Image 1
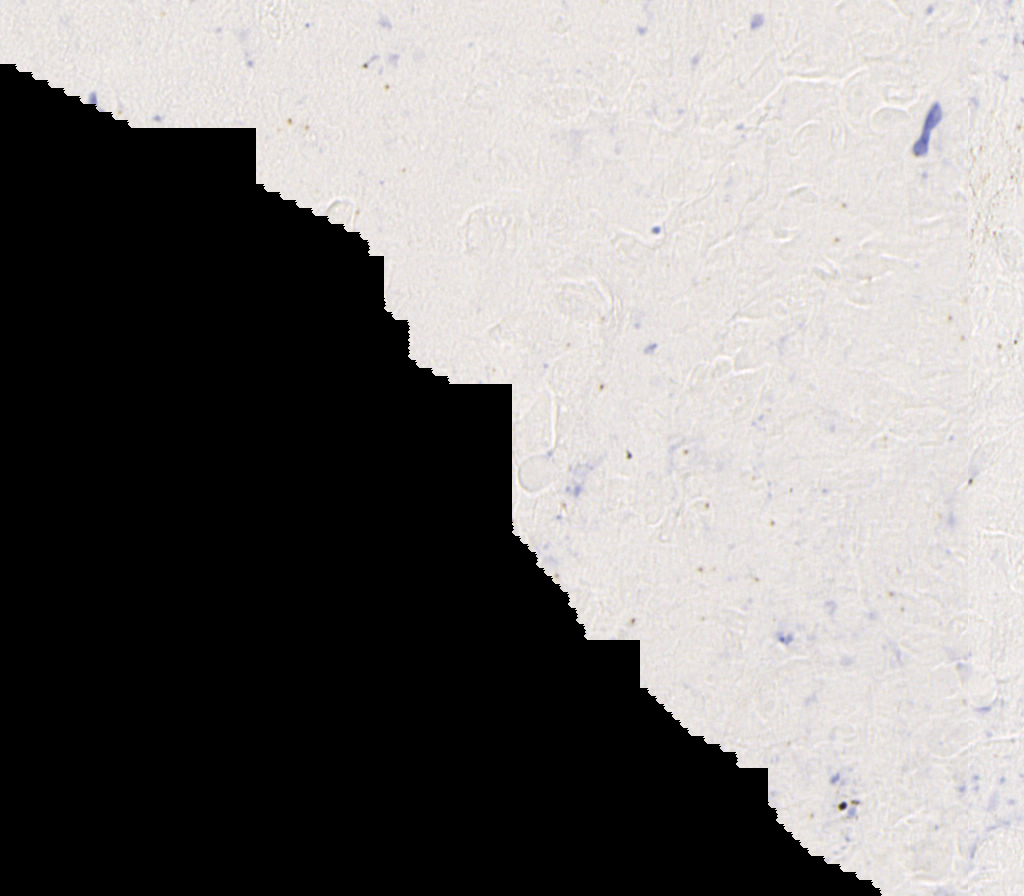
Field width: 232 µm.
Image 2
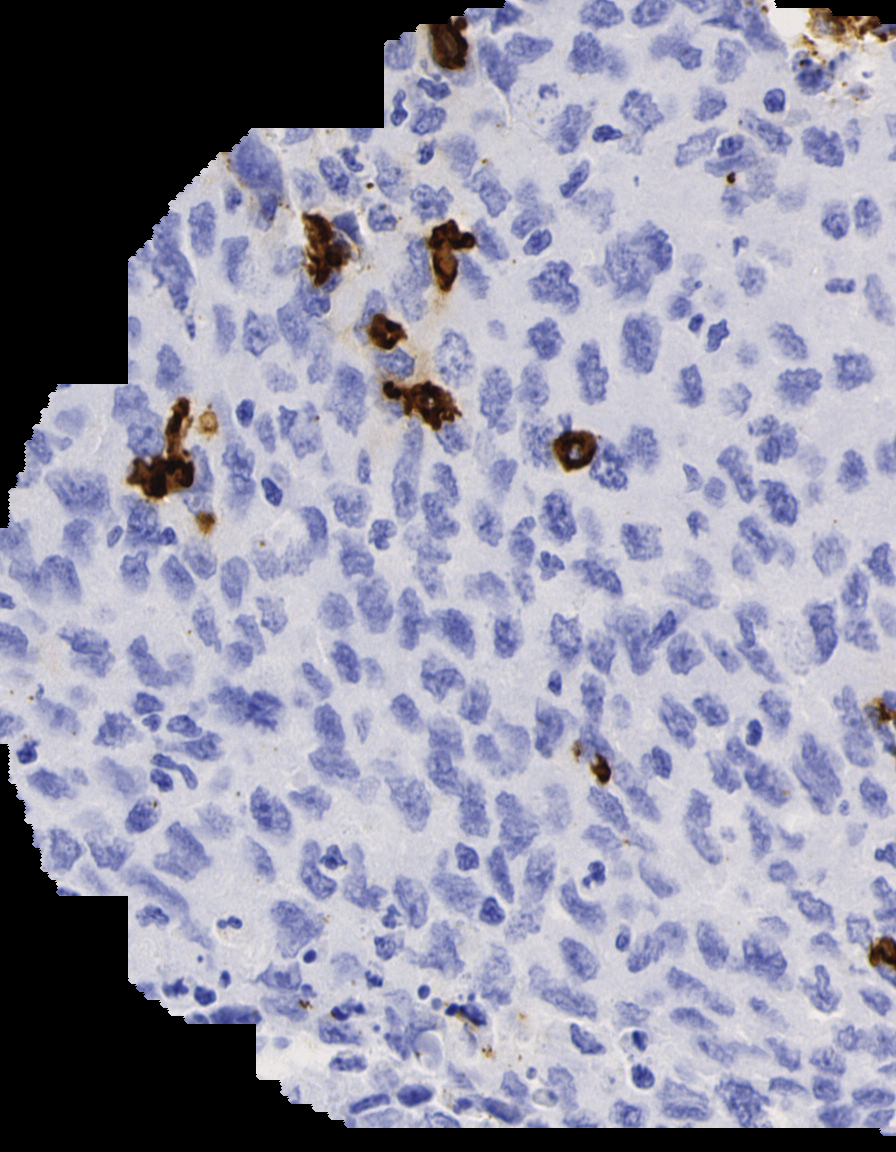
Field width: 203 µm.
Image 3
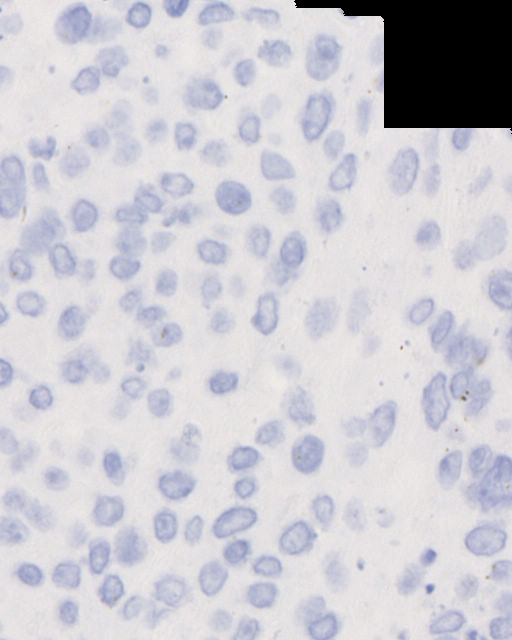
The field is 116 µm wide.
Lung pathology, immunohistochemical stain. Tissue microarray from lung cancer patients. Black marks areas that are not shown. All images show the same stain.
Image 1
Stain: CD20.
The region was marked as necrosis.
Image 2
Predominantly tumor.
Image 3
Tumor.